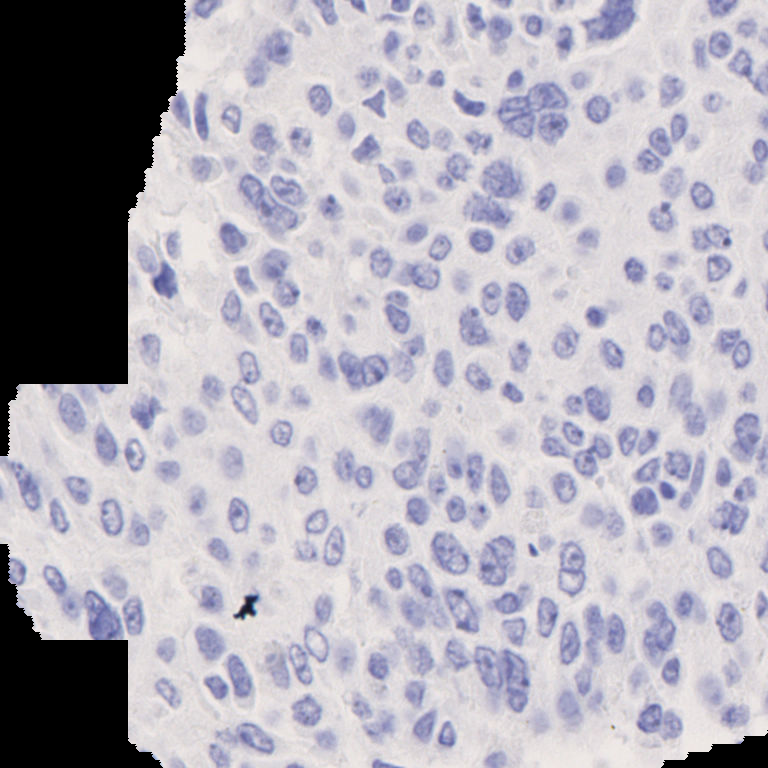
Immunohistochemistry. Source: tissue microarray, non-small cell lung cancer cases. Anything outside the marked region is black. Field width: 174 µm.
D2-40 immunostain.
{"tissue": "tumor"}